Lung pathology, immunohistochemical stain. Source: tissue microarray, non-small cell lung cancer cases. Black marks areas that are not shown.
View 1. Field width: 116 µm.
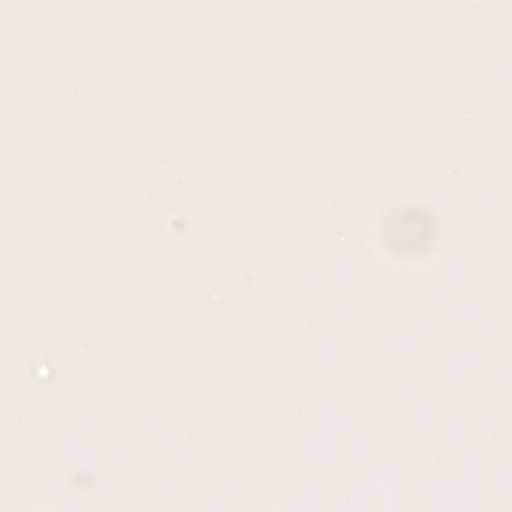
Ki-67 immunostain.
Labeled "background".
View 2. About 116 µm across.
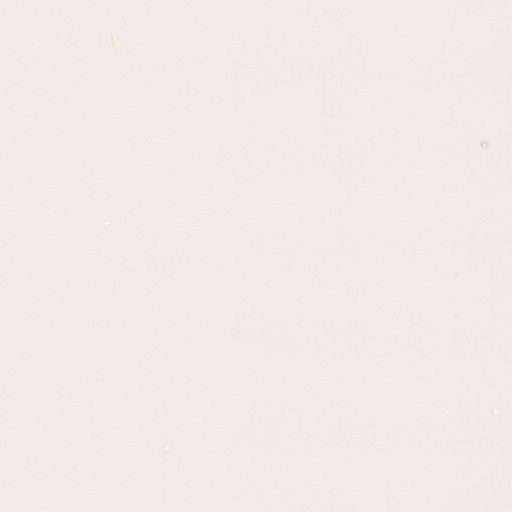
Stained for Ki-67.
Labeled "background".
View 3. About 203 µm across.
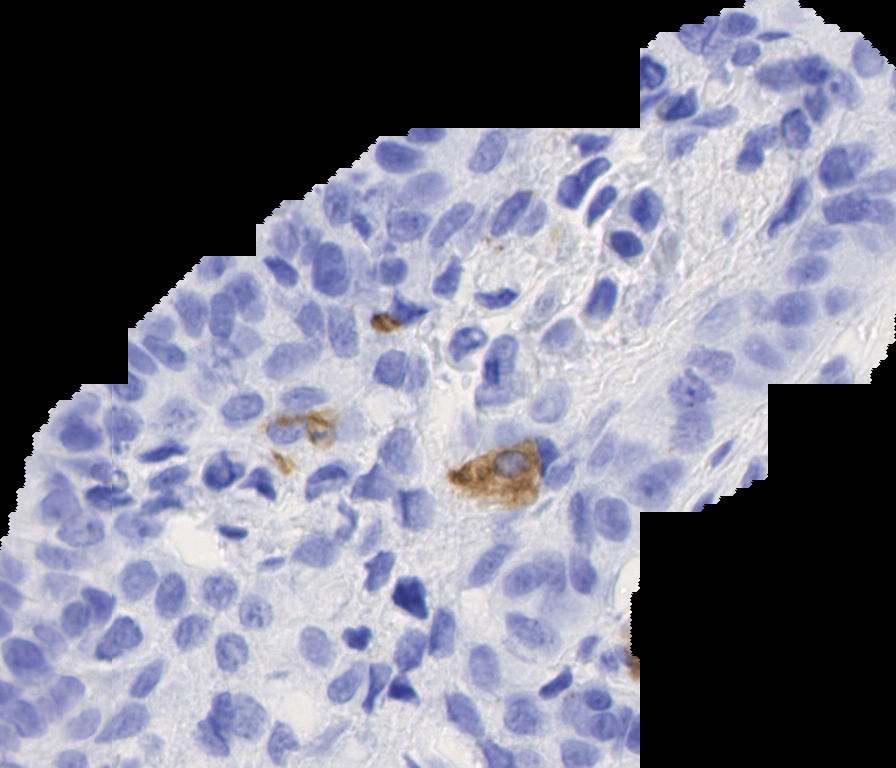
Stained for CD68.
This field shows tumor.
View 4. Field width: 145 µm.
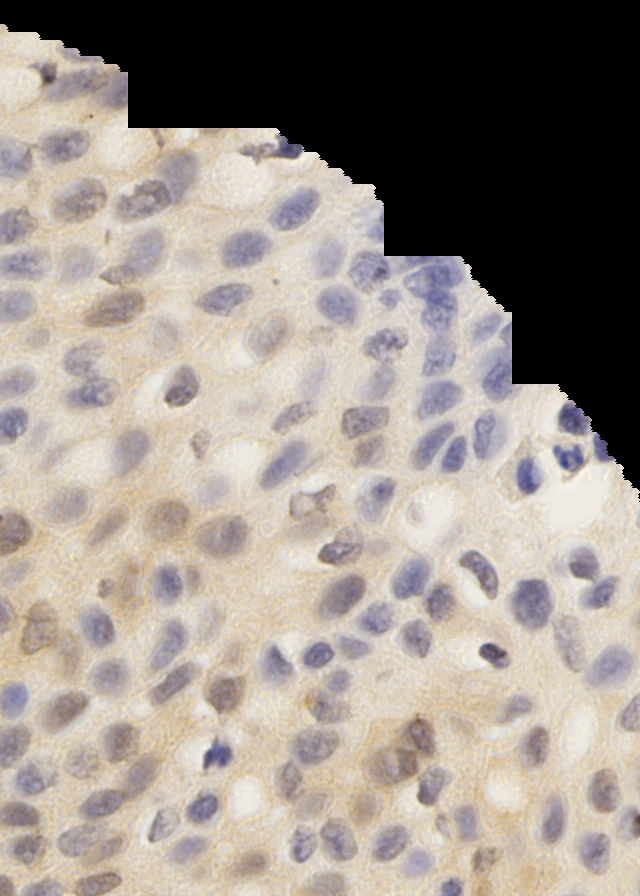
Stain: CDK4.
Tumor.
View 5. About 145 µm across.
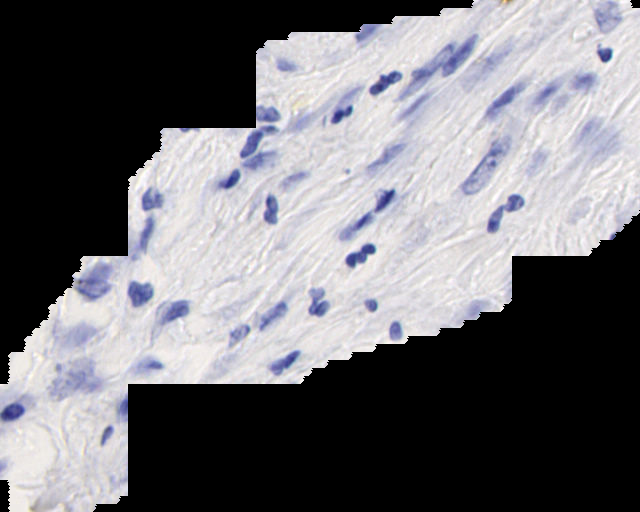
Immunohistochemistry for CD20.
Tissue type: stroma.
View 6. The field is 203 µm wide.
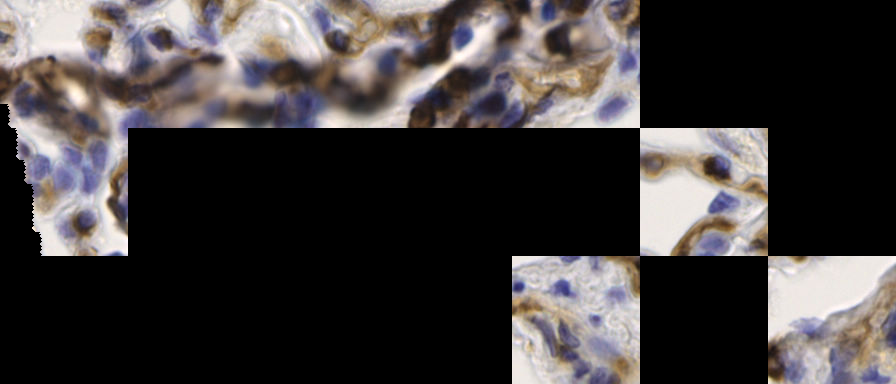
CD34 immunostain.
Predominantly alveolar tissue.